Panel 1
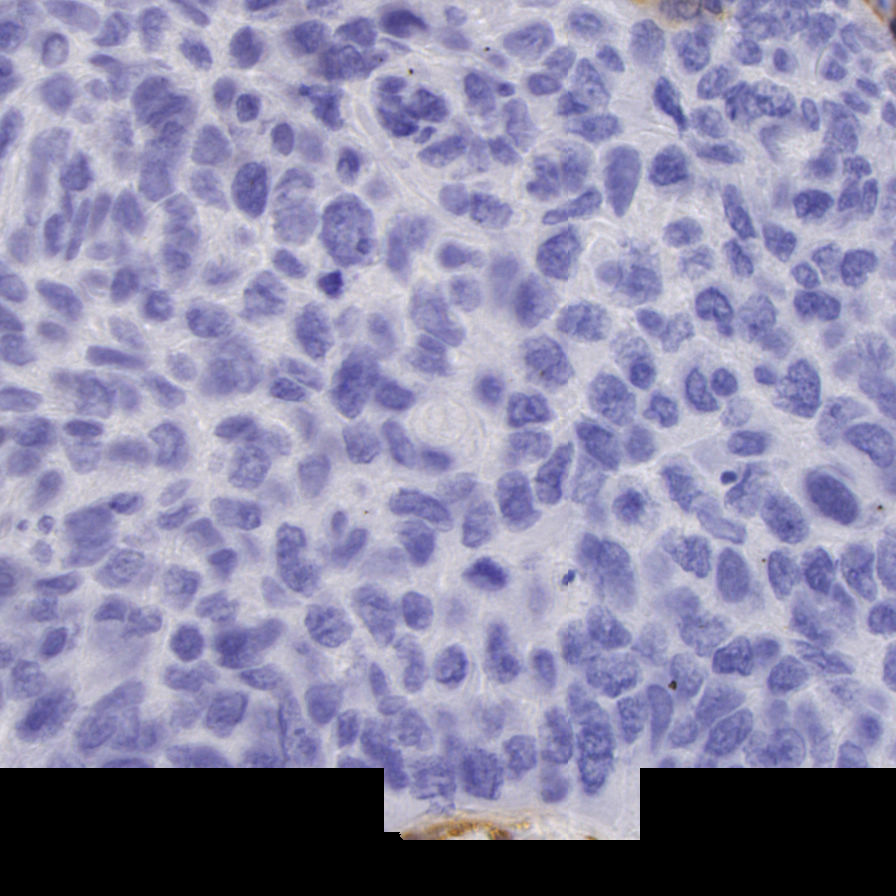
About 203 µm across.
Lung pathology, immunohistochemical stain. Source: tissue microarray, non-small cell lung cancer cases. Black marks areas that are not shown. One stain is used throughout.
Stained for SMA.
Tissue type: tumor.
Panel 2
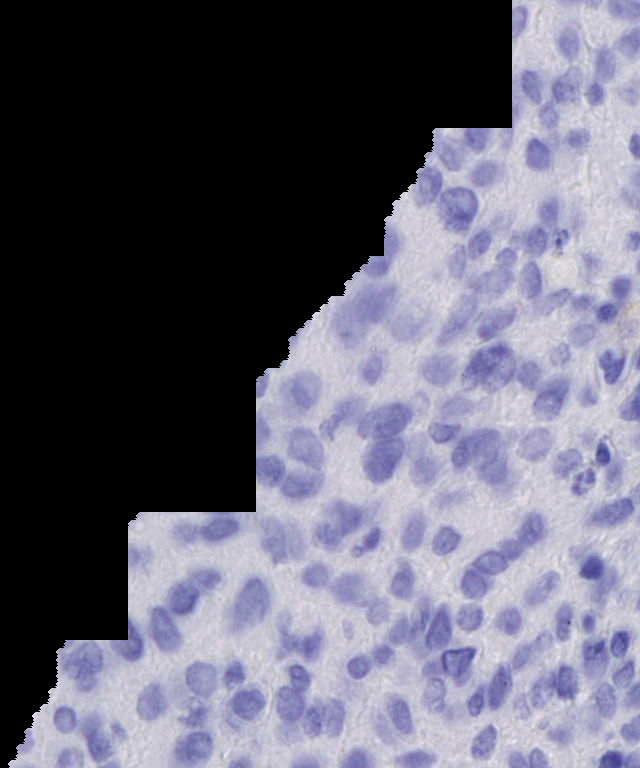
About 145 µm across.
The region was marked as tumor.
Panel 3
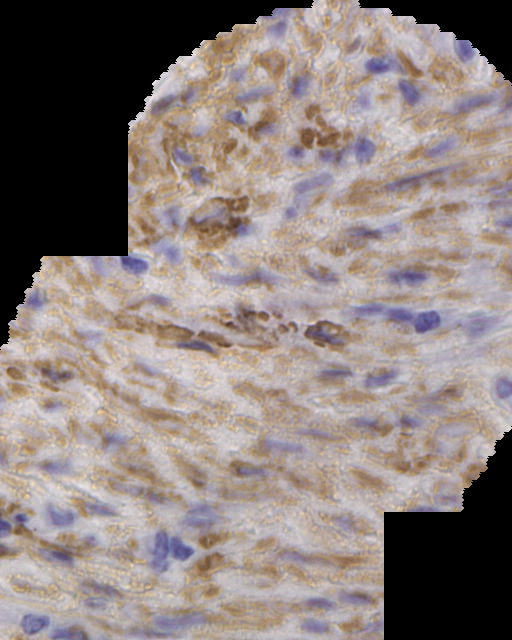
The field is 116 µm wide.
Stroma.